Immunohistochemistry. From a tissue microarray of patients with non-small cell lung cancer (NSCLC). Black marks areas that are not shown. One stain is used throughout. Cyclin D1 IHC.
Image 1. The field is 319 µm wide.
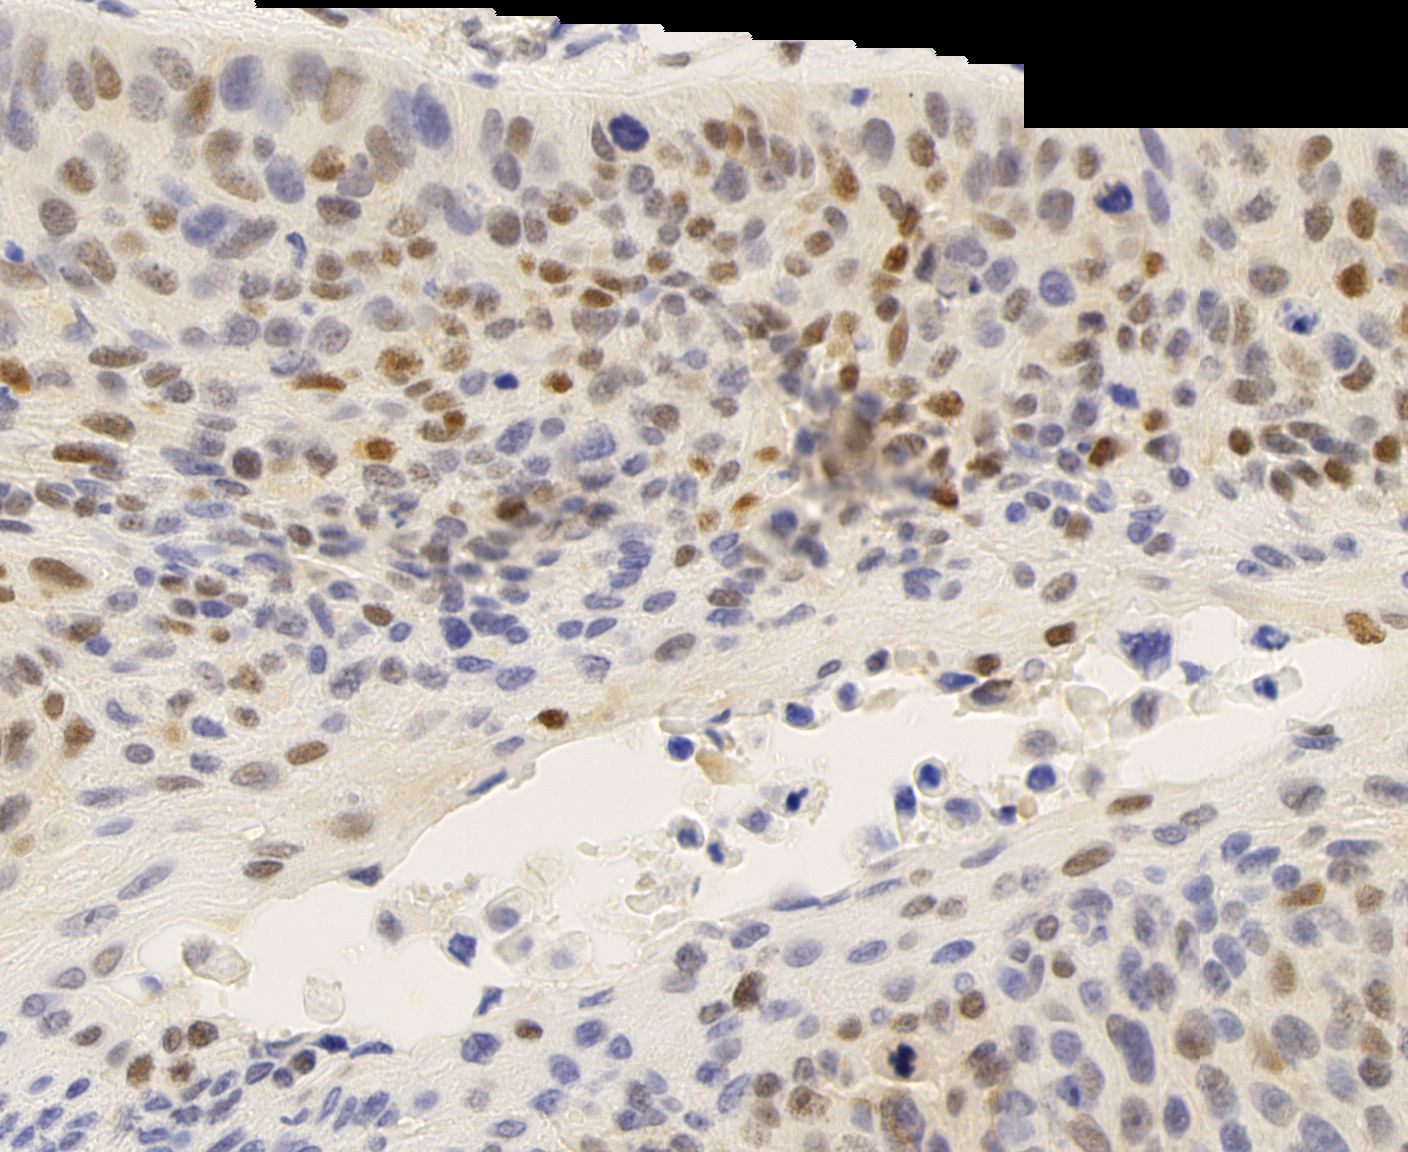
Tissue: tumor
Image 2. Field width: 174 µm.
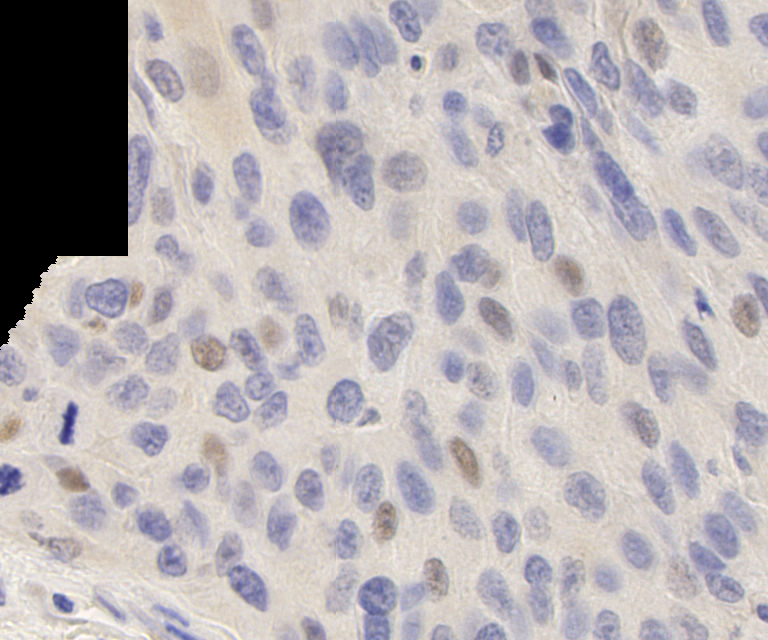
Tissue: tumor